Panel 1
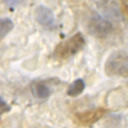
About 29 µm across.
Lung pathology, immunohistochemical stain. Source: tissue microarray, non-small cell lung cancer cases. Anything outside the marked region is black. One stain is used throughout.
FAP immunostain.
Tissue type: alveoli.
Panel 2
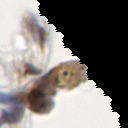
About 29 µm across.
The field consists mainly of alveoli.